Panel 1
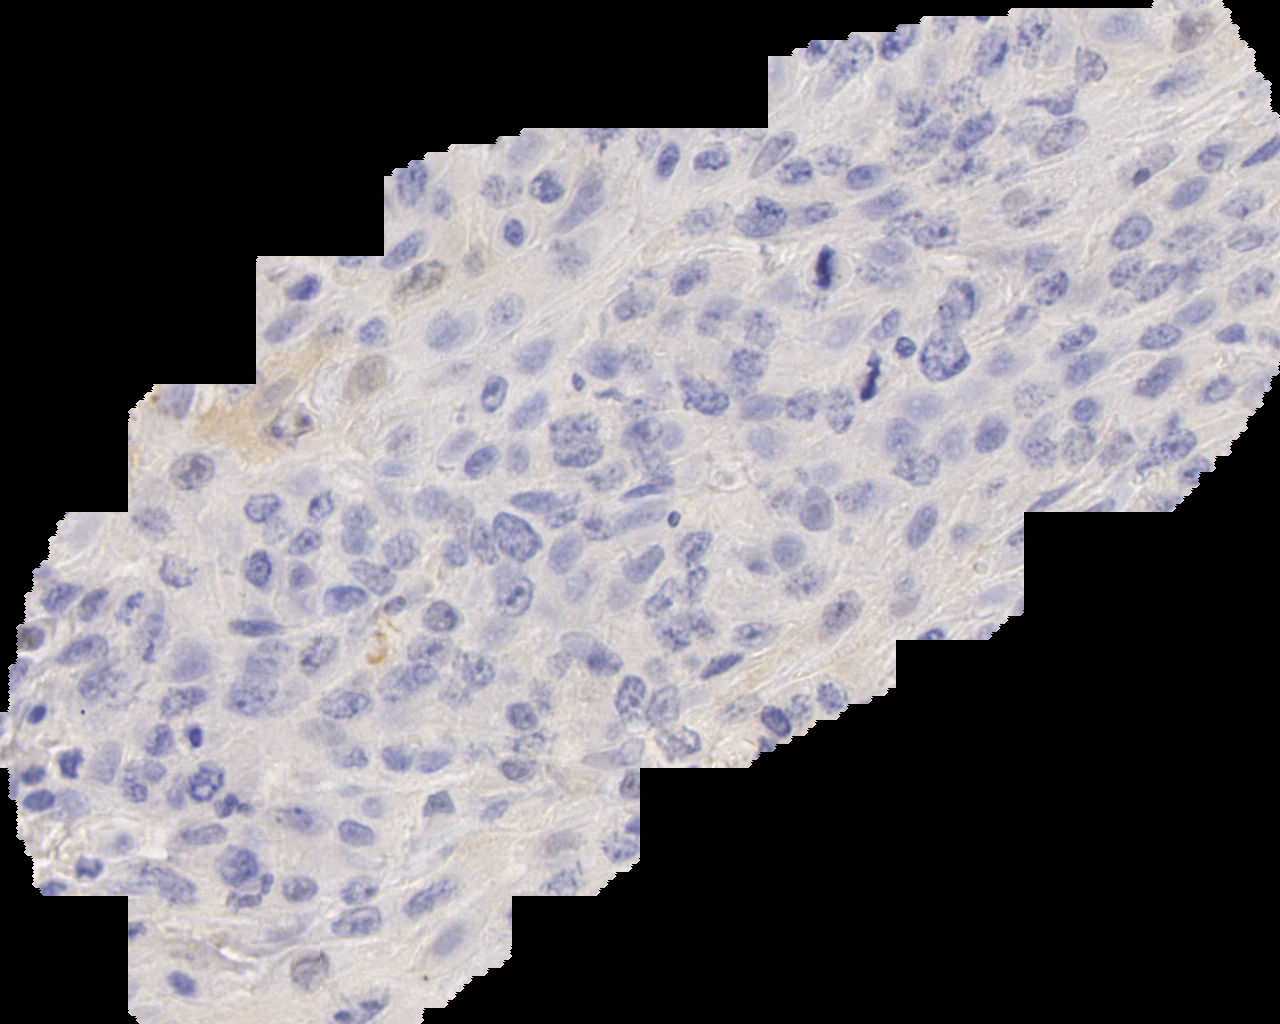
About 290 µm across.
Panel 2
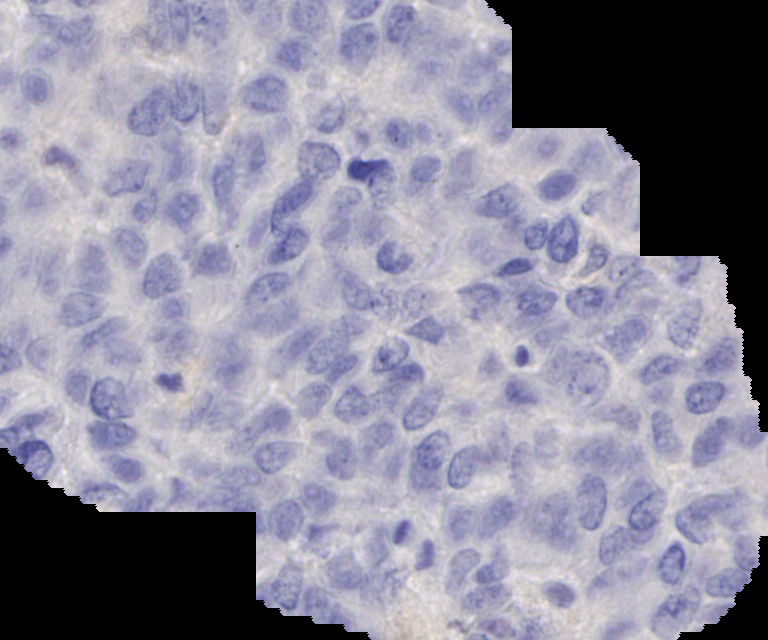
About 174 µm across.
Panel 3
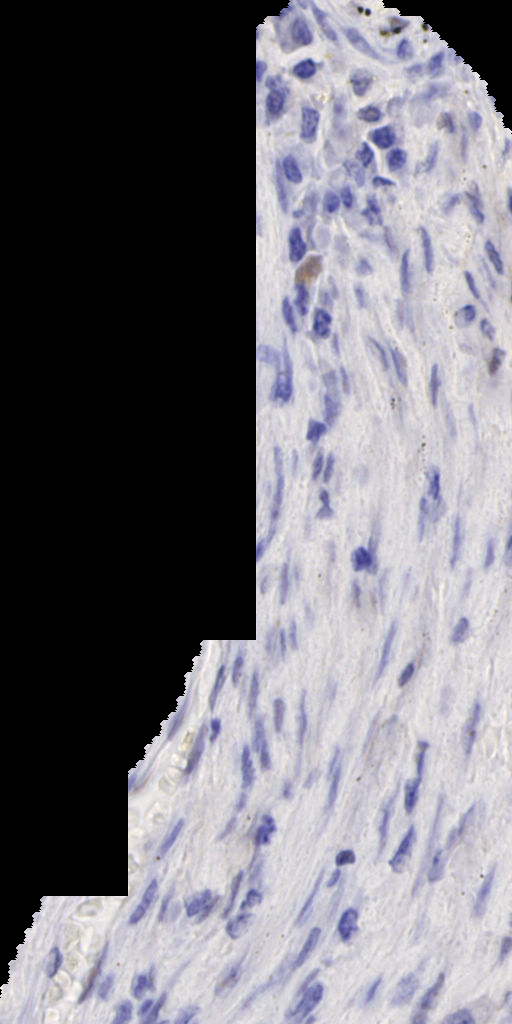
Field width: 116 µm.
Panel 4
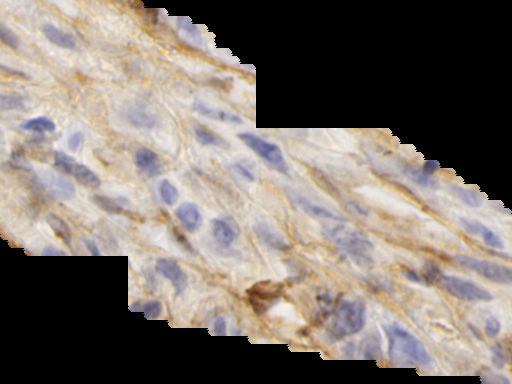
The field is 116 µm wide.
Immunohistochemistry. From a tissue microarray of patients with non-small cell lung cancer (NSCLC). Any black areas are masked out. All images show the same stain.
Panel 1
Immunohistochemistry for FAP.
The region was marked as tumor cells.
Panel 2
Predominantly tumor cells.
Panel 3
The field consists mainly of stroma.
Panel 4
Predominantly stroma.